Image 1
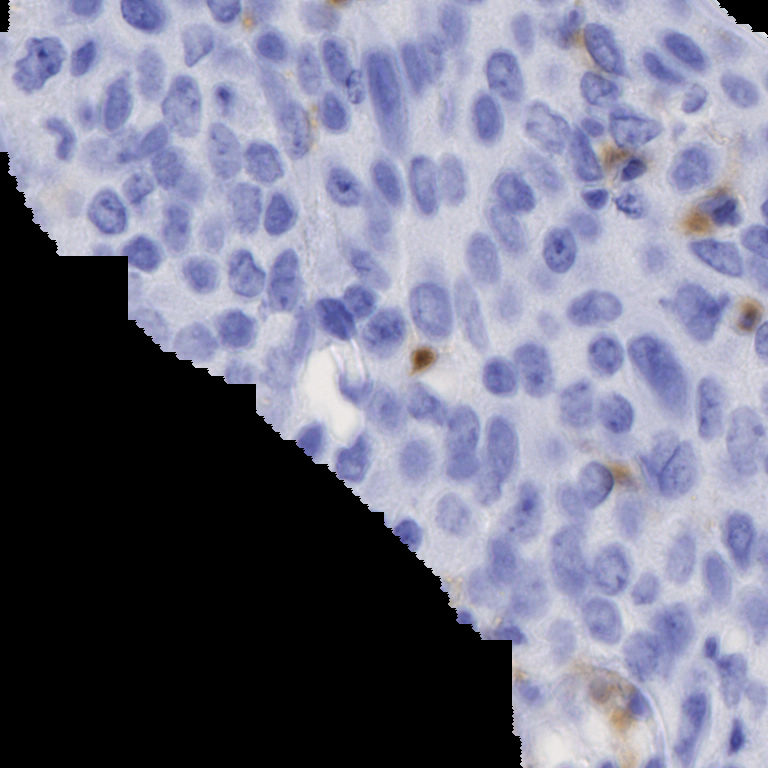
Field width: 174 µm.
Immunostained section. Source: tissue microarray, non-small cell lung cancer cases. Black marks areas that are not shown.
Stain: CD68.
Tumor cells.
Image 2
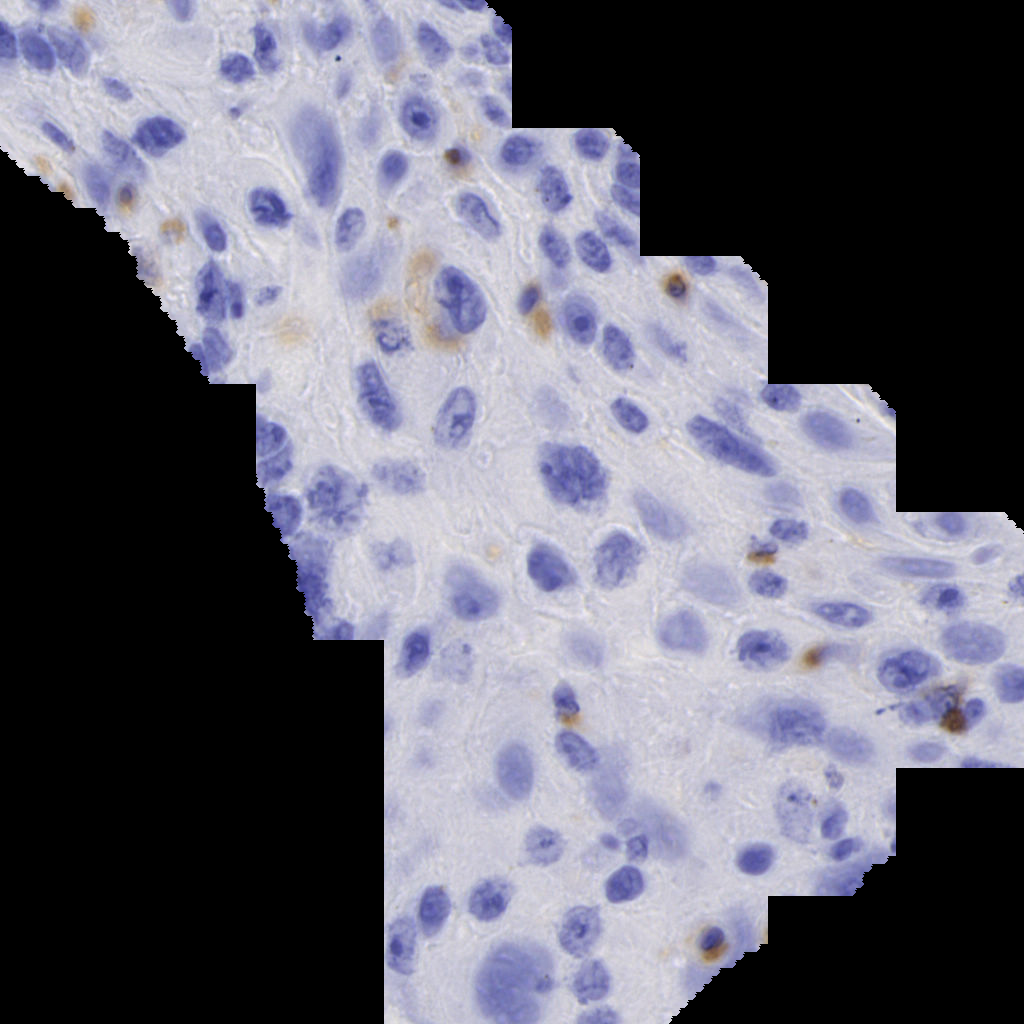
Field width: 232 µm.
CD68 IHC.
Tissue type: tumor cells.
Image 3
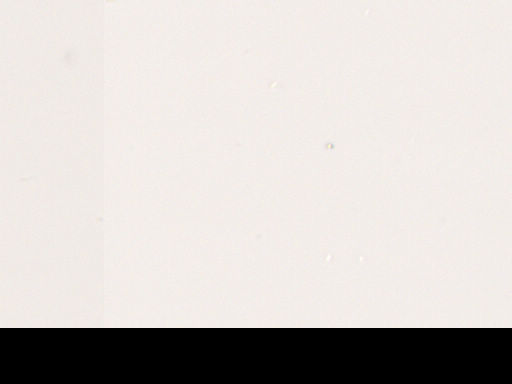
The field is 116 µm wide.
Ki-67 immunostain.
Labeled "background".
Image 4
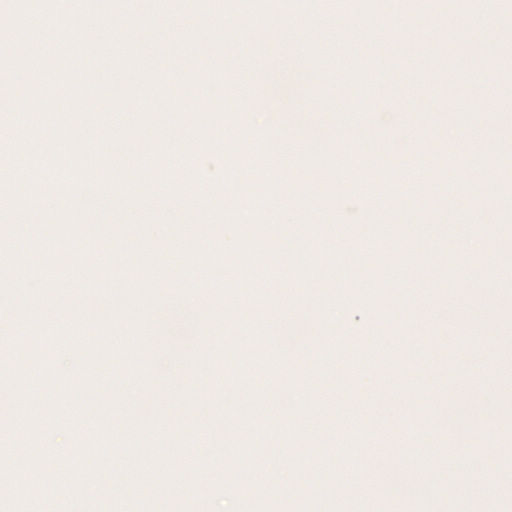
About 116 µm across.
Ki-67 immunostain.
Tissue type: background.
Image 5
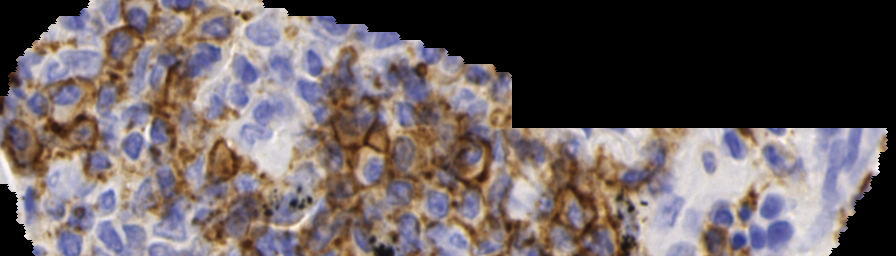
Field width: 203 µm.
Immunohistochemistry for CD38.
Immune cells.
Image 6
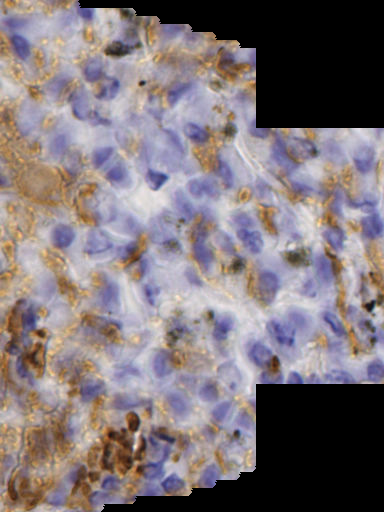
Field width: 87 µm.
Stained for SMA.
Tissue type: stroma.